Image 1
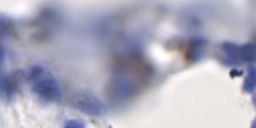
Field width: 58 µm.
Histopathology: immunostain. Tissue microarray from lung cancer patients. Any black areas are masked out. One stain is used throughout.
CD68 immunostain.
This field shows alveoli.
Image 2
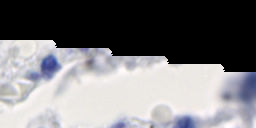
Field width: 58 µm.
The field consists mainly of alveoli.
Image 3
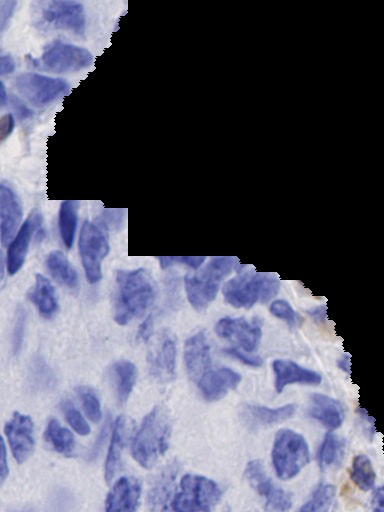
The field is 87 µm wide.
Predominantly tumor cells.
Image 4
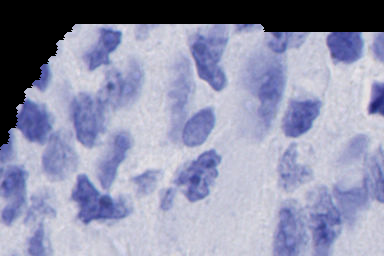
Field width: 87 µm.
Predominantly tumor cells.